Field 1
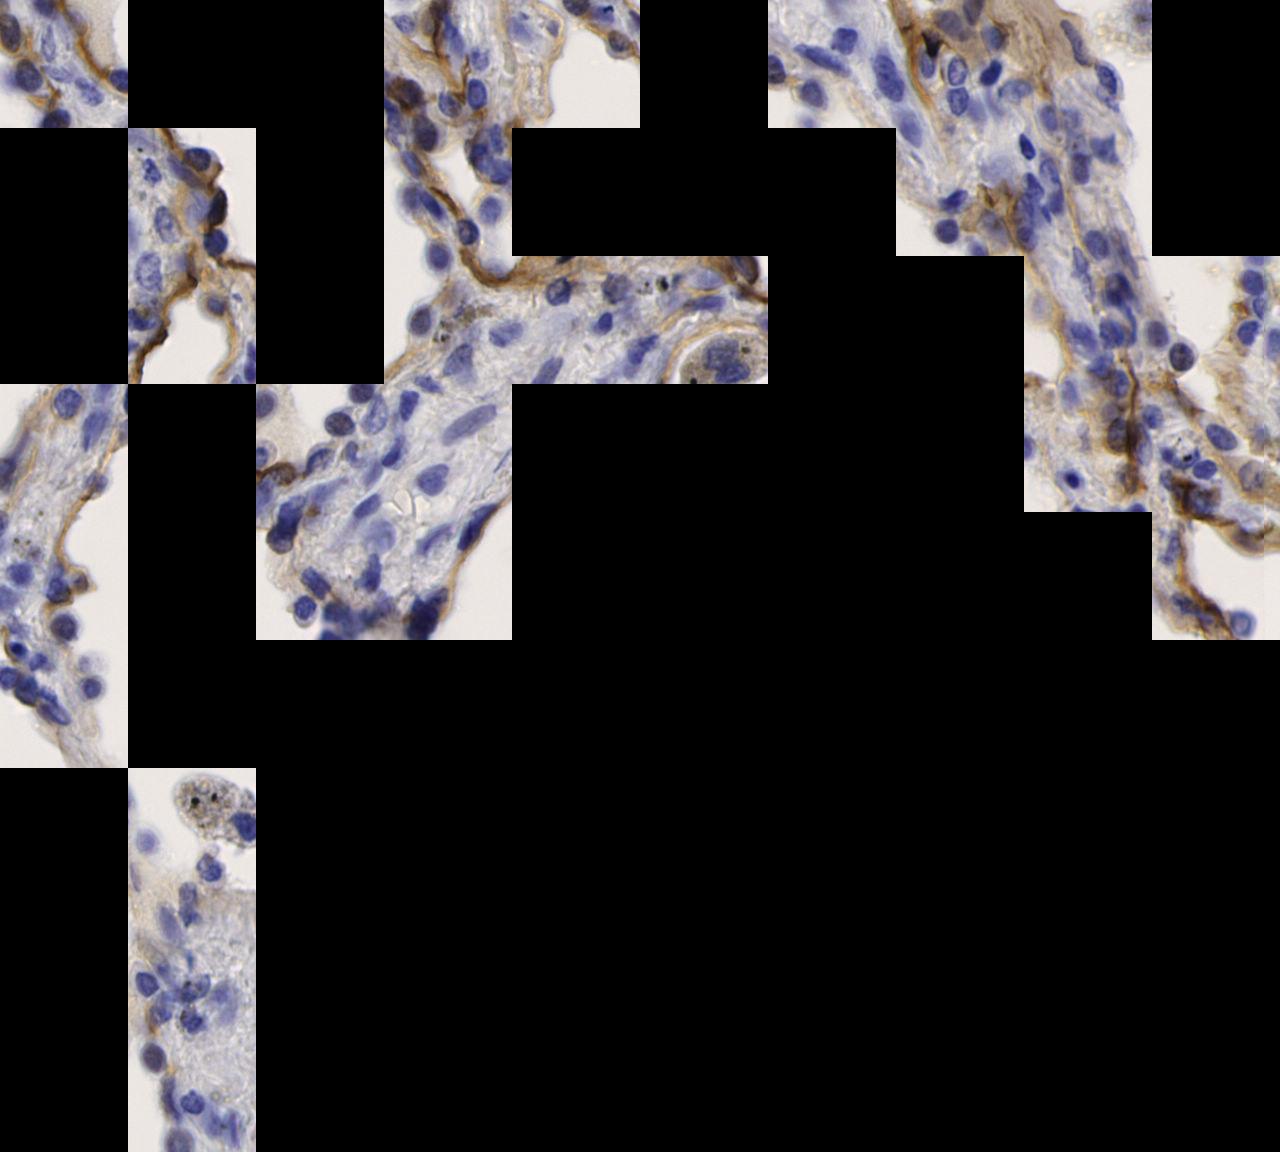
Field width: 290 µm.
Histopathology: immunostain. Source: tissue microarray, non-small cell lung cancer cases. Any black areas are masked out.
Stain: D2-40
Tissue: alveoli
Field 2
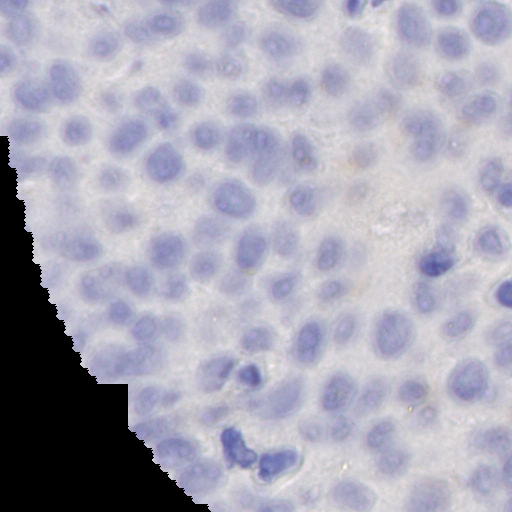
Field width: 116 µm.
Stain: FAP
Tissue: tumor